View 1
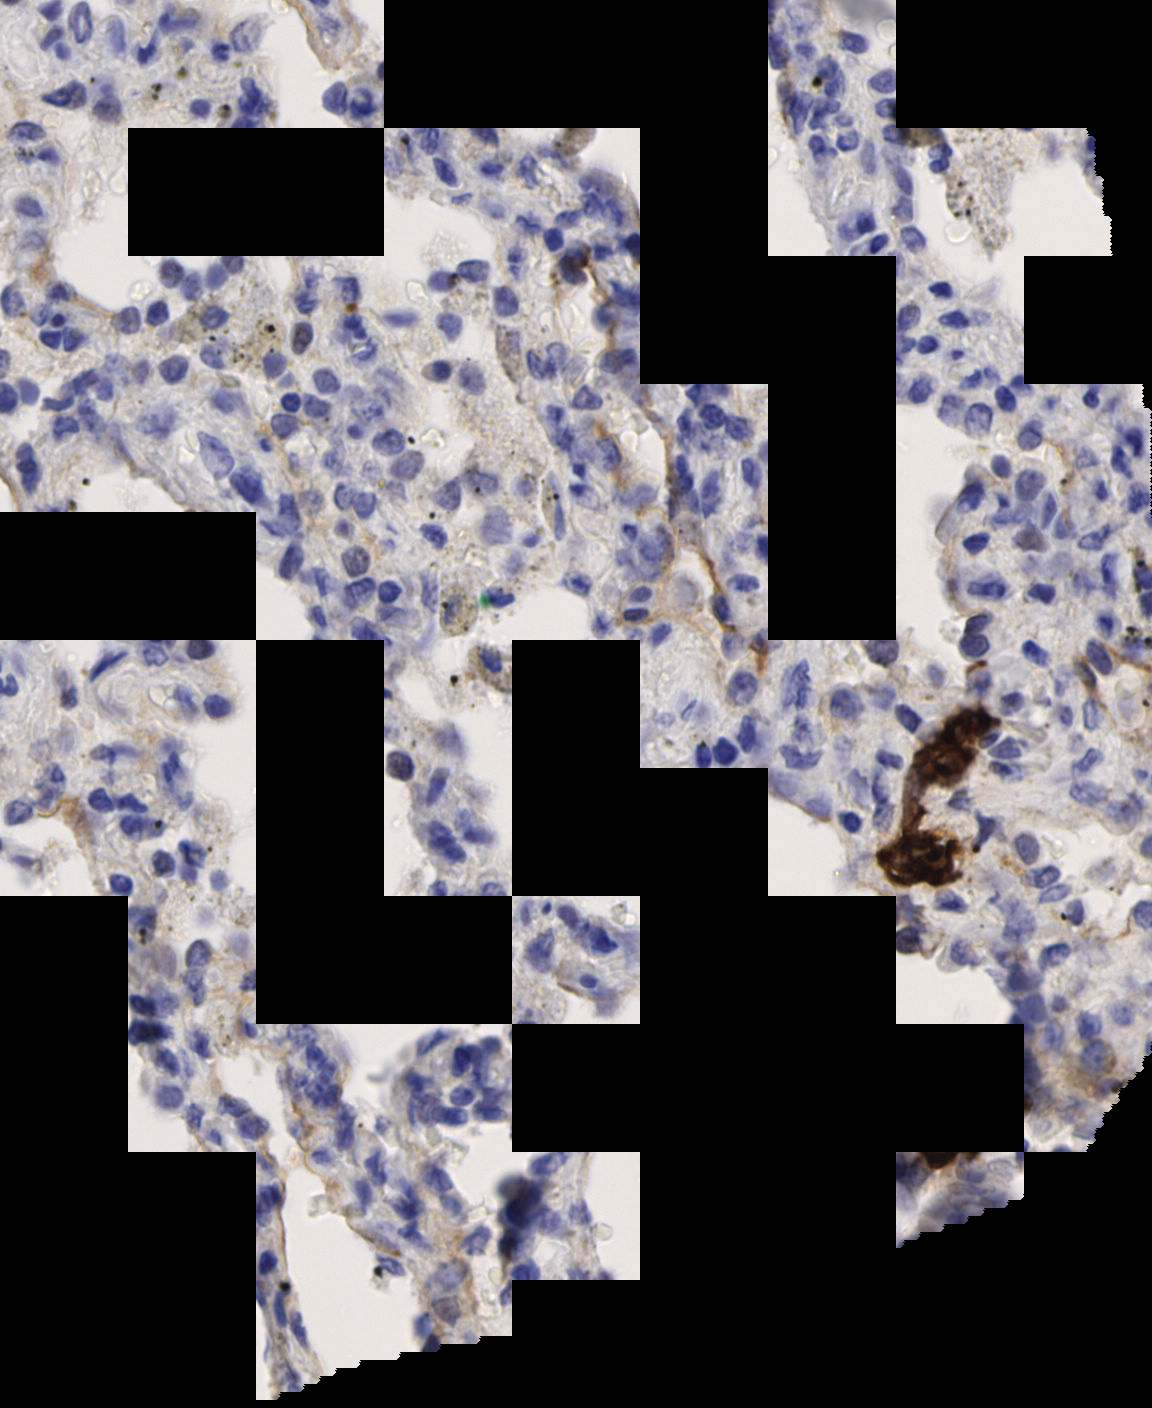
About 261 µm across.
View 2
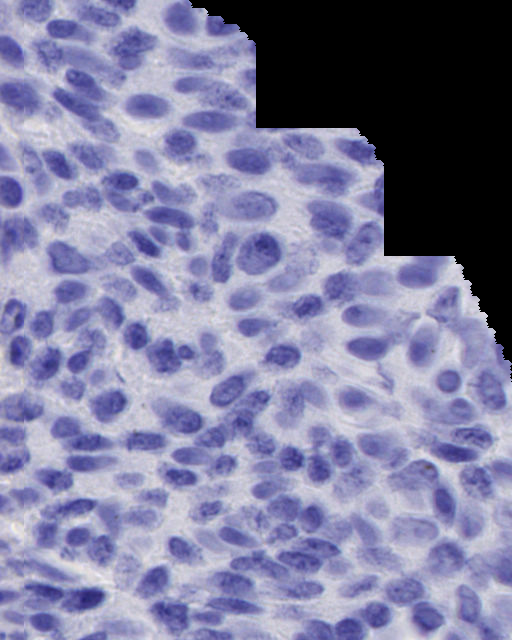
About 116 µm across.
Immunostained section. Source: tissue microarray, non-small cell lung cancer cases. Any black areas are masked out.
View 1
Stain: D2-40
Tissue: alveoli
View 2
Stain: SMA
Tissue: tumor